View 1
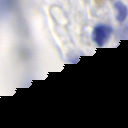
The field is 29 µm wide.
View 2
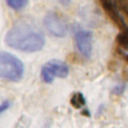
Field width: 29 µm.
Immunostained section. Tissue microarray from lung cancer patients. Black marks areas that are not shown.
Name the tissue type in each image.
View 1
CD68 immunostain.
Alveoli.
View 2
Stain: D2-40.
Alveoli.